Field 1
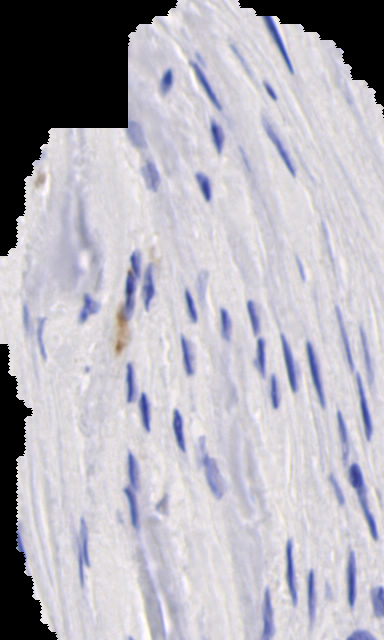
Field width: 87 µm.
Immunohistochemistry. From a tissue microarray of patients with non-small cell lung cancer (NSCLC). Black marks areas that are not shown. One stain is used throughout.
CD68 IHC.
The field consists mainly of stroma.
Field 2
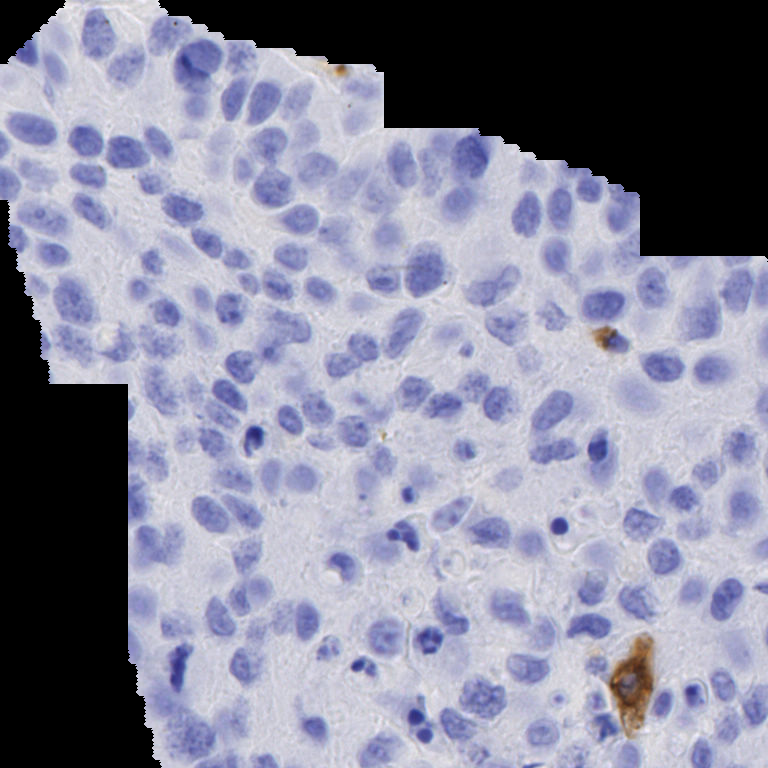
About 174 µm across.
Predominantly tumor cells.
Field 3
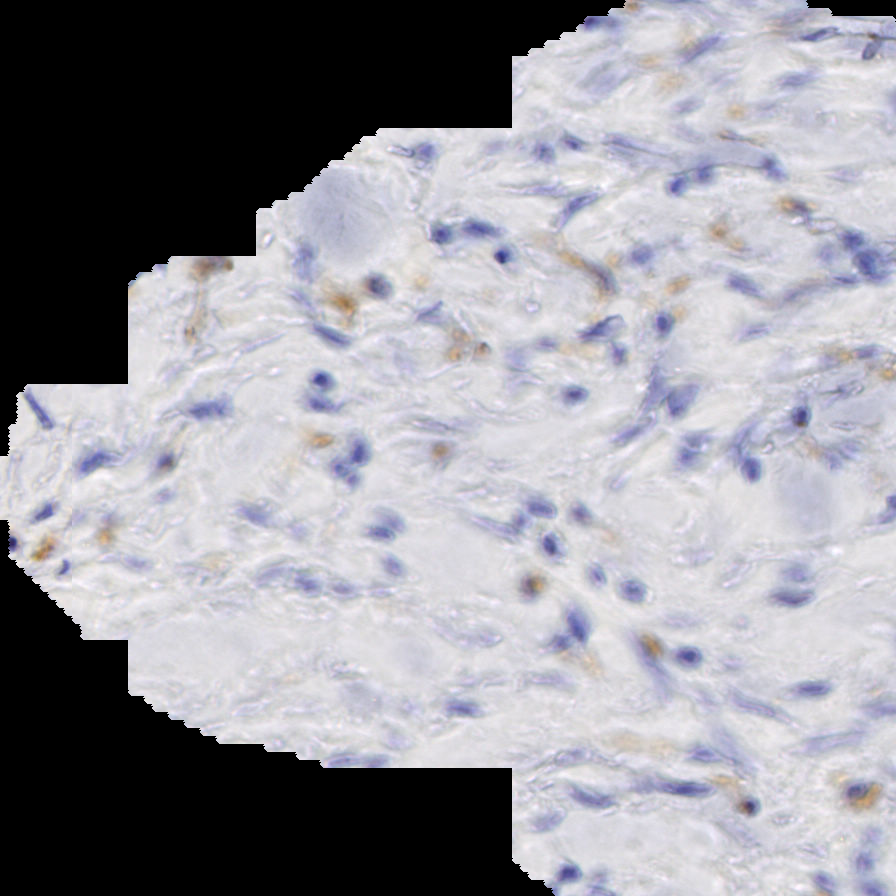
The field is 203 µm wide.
The field consists mainly of stroma.
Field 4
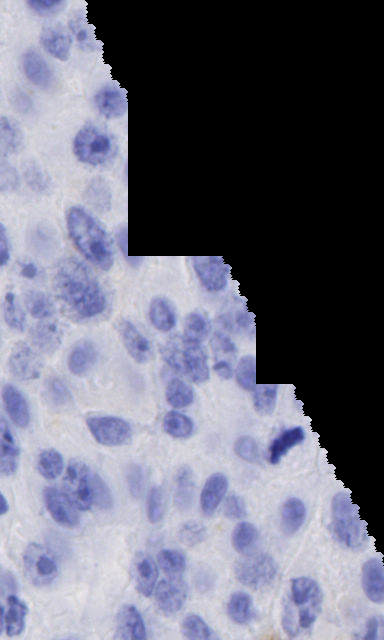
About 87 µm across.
Tumor cells.